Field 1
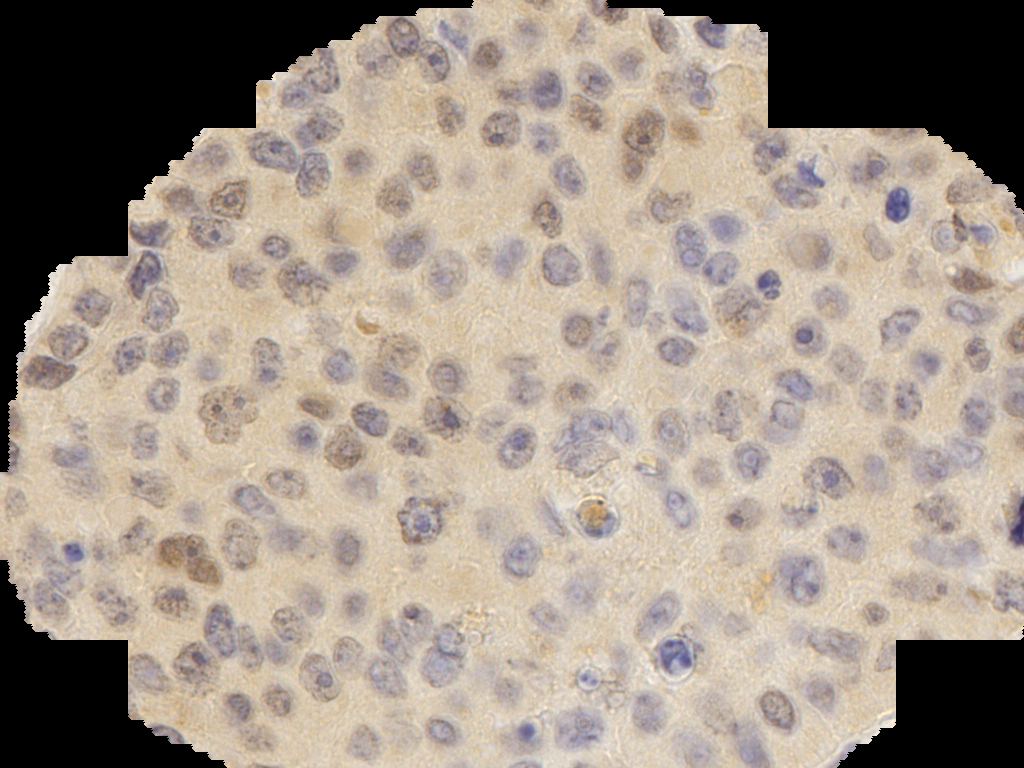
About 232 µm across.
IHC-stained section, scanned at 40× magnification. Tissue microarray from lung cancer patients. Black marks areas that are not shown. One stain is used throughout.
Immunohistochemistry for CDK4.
This field shows tumor tissue.
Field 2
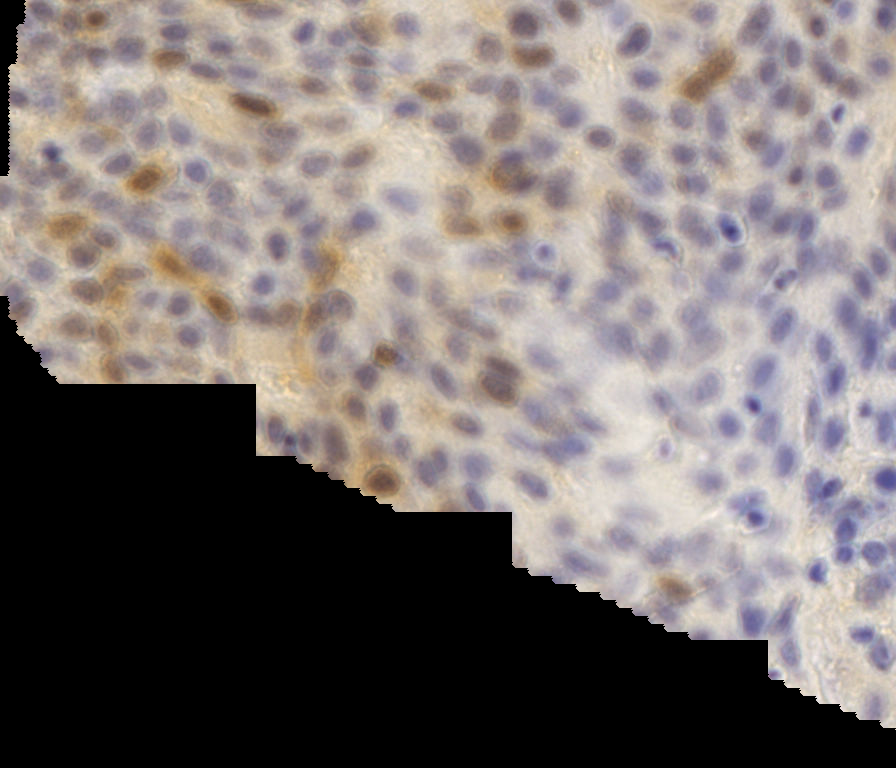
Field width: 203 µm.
Predominantly tumor tissue.
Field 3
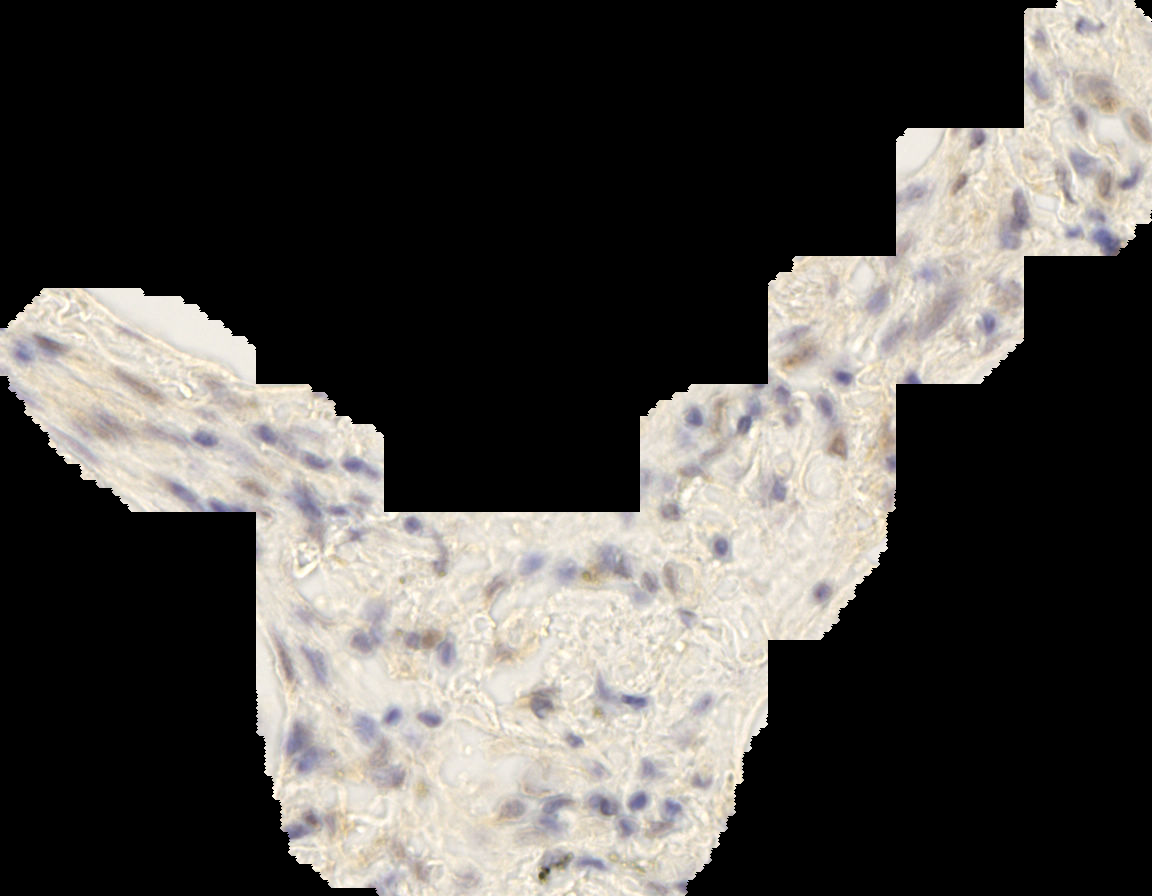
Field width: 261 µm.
This field shows stroma.